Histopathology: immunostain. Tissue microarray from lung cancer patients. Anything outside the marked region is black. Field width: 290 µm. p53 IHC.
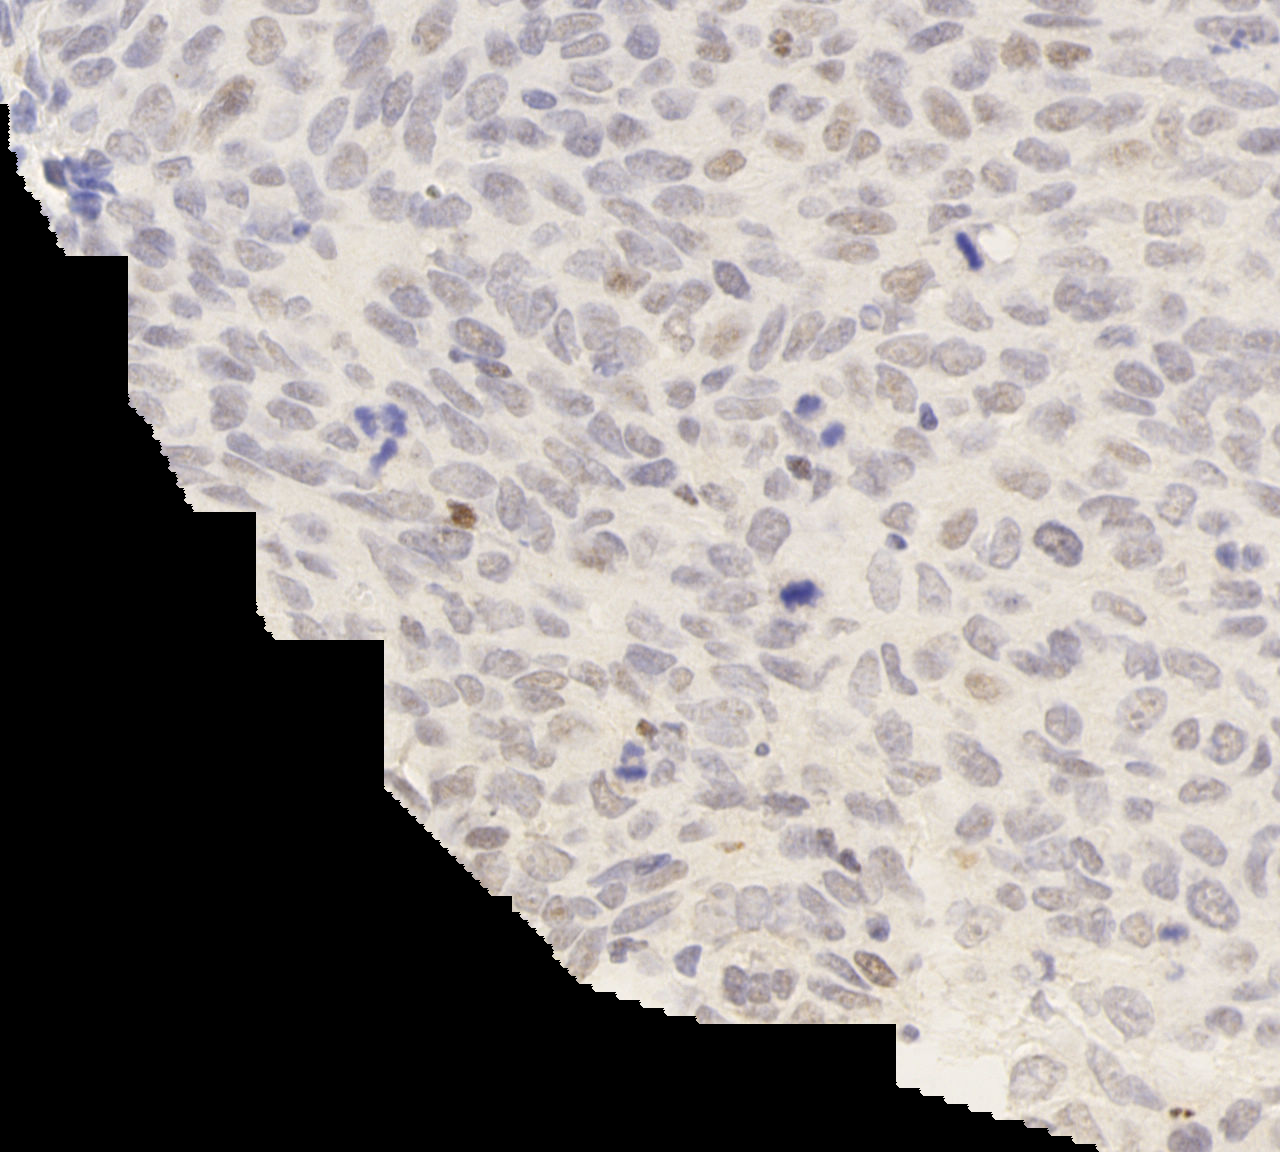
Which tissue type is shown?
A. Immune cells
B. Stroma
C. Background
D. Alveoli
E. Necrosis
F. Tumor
F. Tumor